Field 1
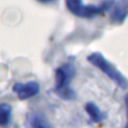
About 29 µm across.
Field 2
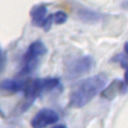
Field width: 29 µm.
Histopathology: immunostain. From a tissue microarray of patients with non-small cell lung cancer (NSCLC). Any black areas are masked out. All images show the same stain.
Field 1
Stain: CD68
Tissue: alveoli
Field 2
Tissue: alveoli